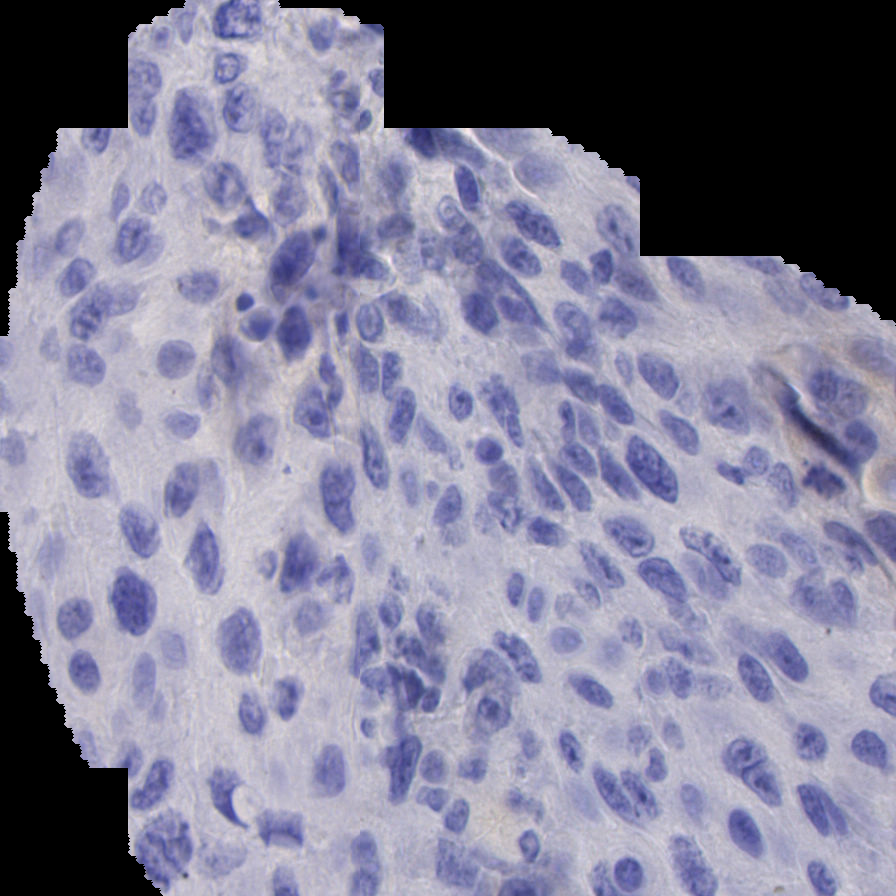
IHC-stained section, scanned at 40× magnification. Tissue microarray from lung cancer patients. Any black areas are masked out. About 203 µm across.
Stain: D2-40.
Predominantly tumor cells.